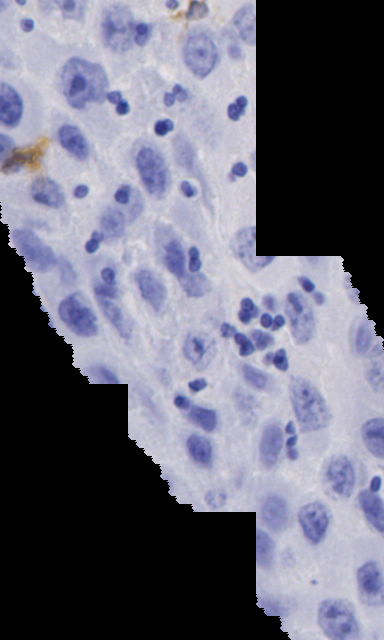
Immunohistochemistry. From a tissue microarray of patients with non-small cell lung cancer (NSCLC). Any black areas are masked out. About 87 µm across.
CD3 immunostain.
The region was marked as tumor.